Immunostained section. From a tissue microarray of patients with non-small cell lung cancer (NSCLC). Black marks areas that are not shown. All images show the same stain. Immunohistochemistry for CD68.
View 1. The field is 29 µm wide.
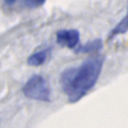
Tissue type: alveoli.
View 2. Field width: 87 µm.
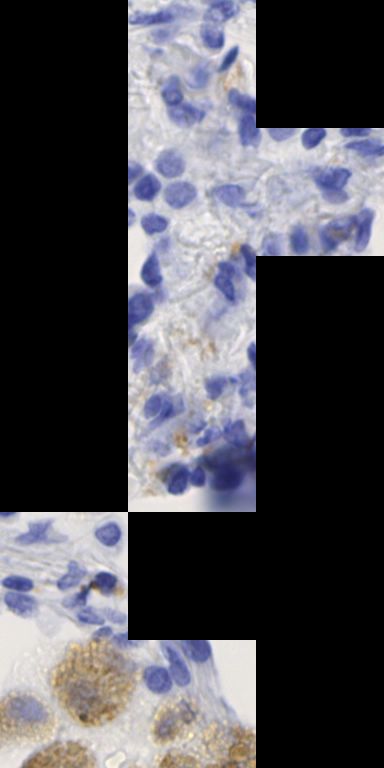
Alveoli.